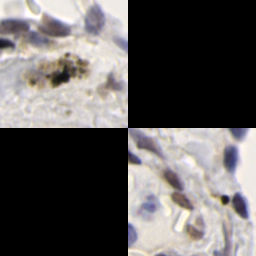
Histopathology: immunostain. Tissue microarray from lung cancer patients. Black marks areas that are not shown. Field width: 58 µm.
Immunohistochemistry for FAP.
{"tissue": "alveoli"}